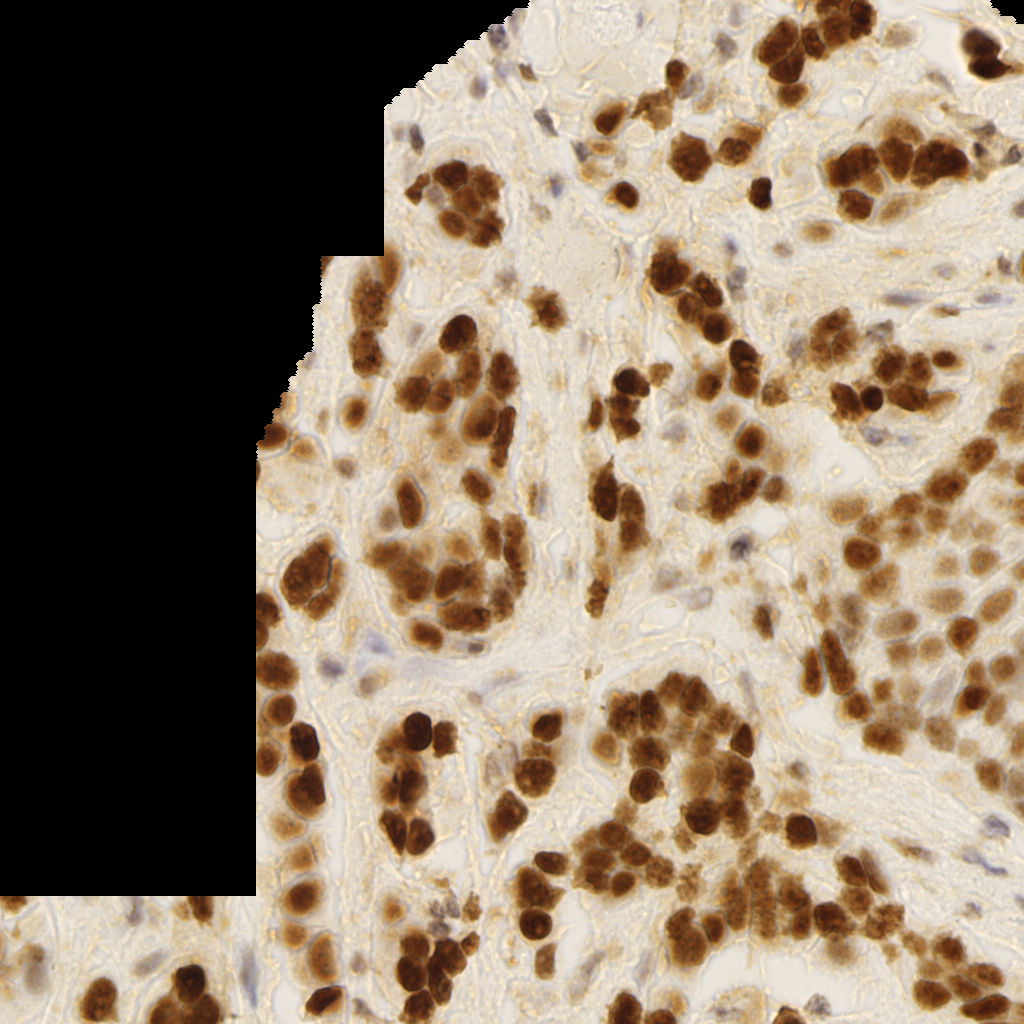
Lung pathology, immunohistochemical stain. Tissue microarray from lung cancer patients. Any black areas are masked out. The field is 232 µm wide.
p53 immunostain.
Tissue type: tumor tissue.